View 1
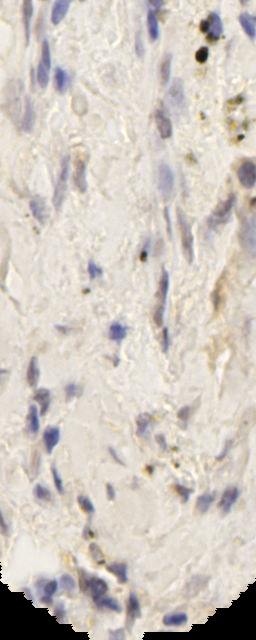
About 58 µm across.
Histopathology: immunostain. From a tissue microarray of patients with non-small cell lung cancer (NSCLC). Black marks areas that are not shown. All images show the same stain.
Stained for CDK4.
Predominantly stroma.
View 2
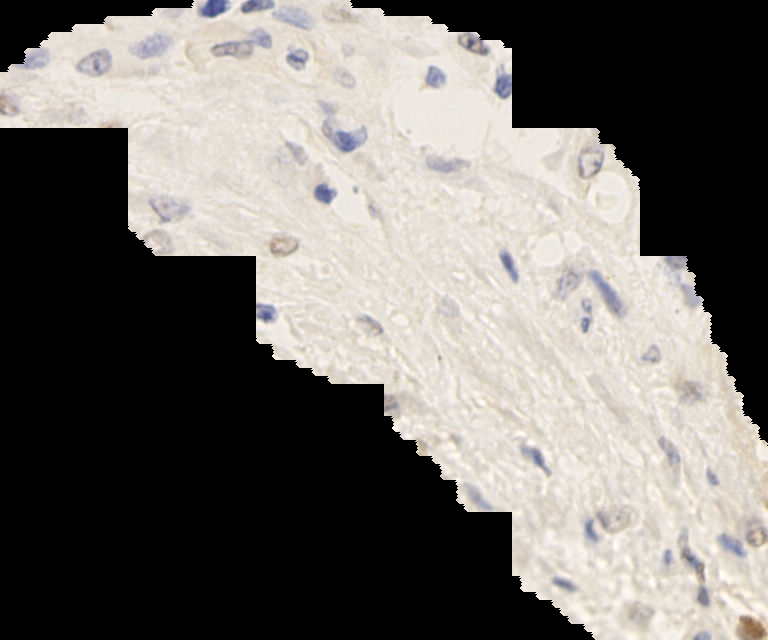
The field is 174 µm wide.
The region was marked as stroma.